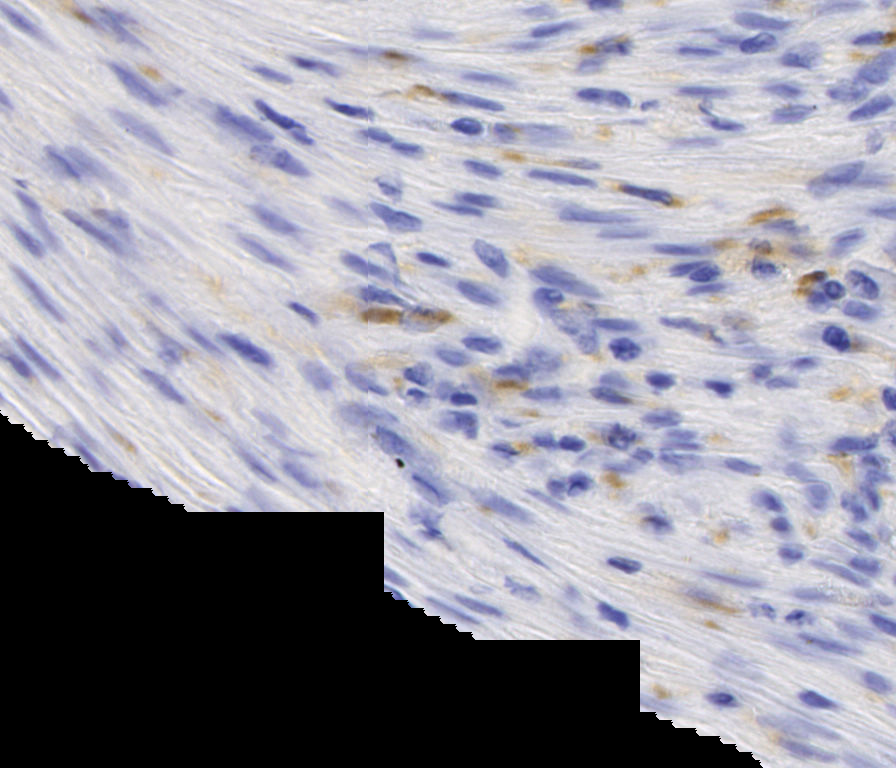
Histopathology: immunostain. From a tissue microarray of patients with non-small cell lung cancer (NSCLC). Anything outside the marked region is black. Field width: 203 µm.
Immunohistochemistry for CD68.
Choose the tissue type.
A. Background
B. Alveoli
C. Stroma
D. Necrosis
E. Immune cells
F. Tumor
C. Stroma